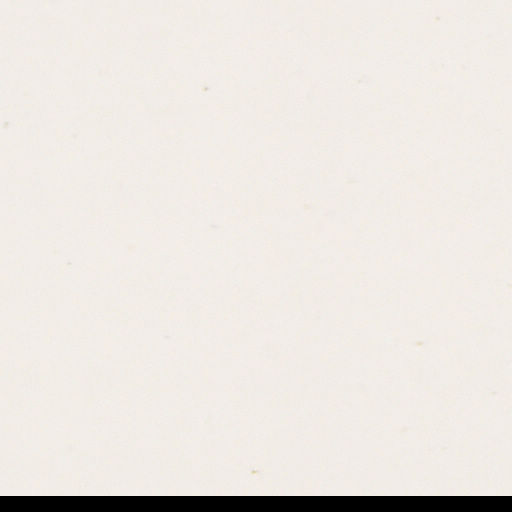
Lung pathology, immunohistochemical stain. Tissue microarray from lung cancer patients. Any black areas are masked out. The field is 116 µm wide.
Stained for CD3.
Tissue type: background.